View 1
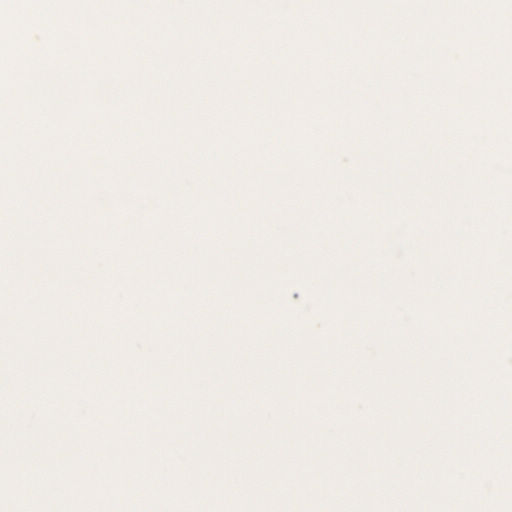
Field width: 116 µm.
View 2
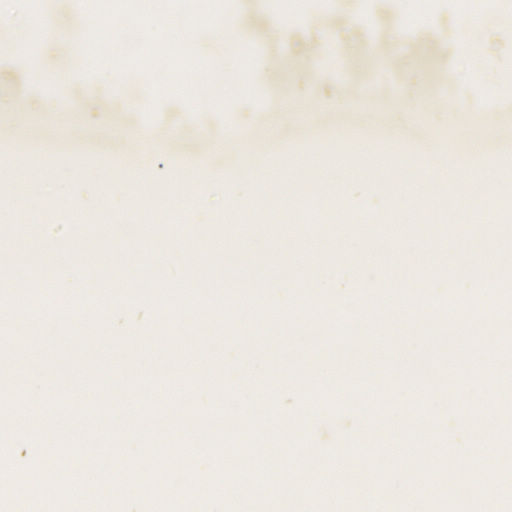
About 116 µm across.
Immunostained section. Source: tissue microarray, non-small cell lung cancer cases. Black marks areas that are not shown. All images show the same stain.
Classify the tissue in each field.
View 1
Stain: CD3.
Background.
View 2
Background.